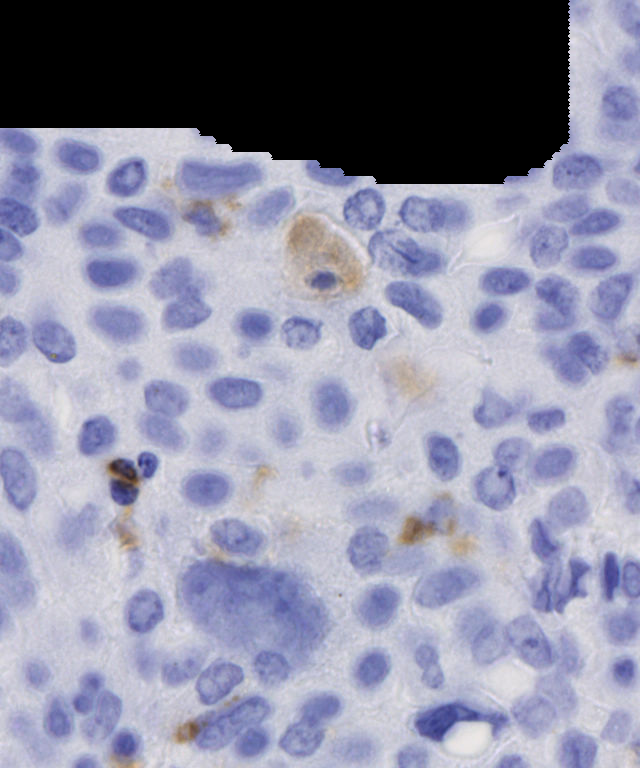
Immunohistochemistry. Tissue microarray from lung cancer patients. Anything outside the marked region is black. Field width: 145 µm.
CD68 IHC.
{"tissue": "tumor"}